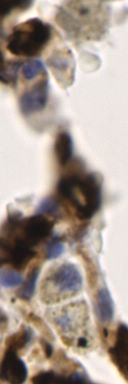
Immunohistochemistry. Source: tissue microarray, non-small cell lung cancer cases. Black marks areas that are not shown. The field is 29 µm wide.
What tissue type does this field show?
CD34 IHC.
Alveoli.